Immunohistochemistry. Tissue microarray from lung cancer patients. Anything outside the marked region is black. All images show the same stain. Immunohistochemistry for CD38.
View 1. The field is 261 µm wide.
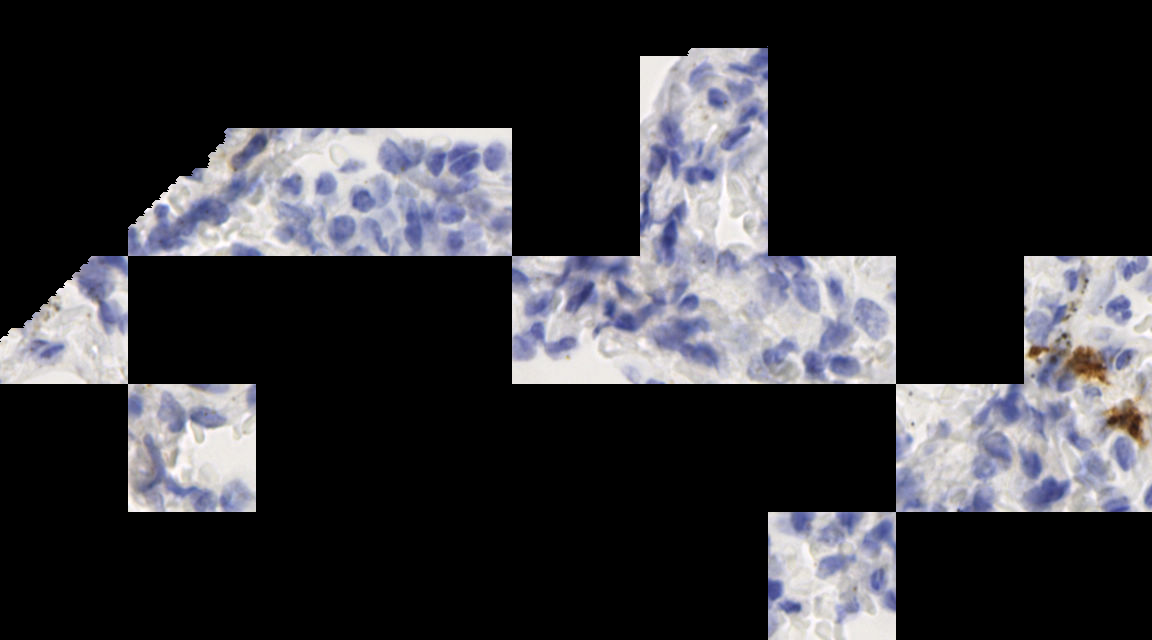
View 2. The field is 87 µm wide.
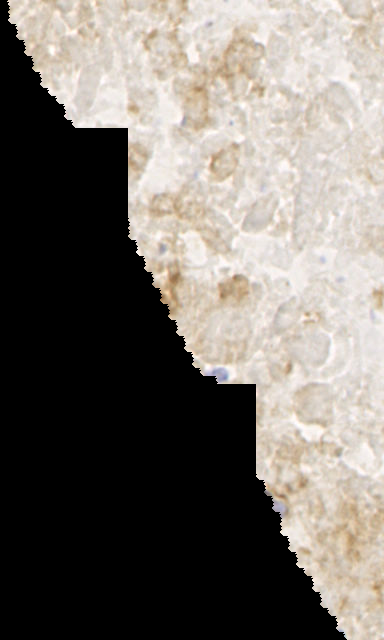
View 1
{"tissue": "alveoli"}
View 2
{"tissue": "necrosis"}